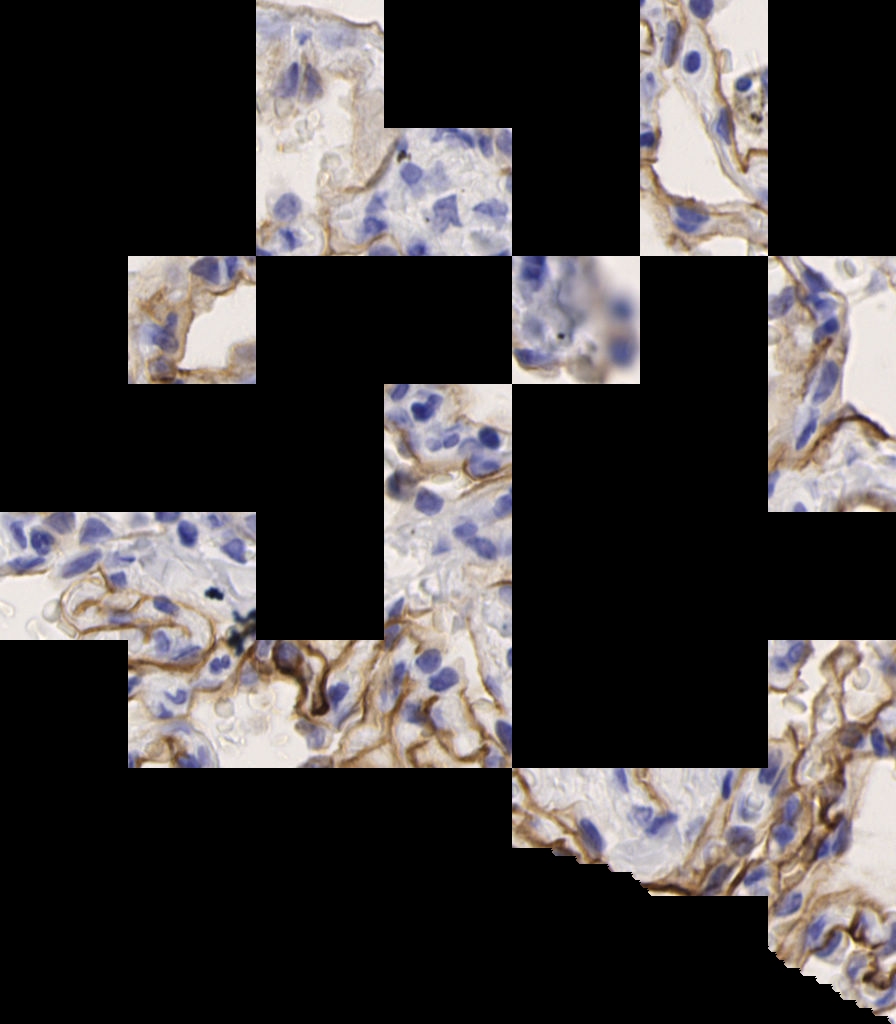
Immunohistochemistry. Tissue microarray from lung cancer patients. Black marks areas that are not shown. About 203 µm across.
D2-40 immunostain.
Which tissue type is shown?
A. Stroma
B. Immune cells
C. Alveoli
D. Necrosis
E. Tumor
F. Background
C. Alveoli